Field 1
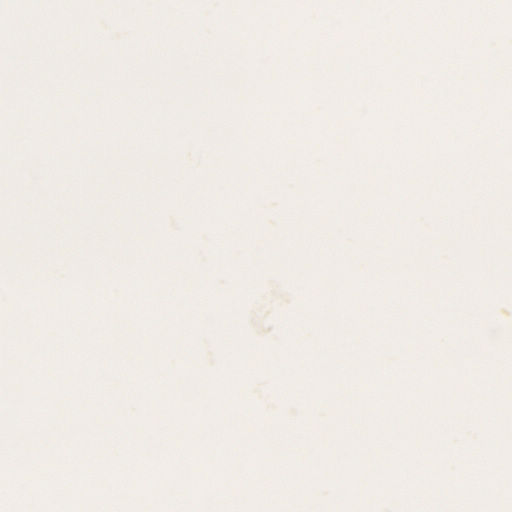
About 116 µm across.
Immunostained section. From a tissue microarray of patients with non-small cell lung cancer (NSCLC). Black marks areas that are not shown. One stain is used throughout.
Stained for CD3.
Labeled "background".
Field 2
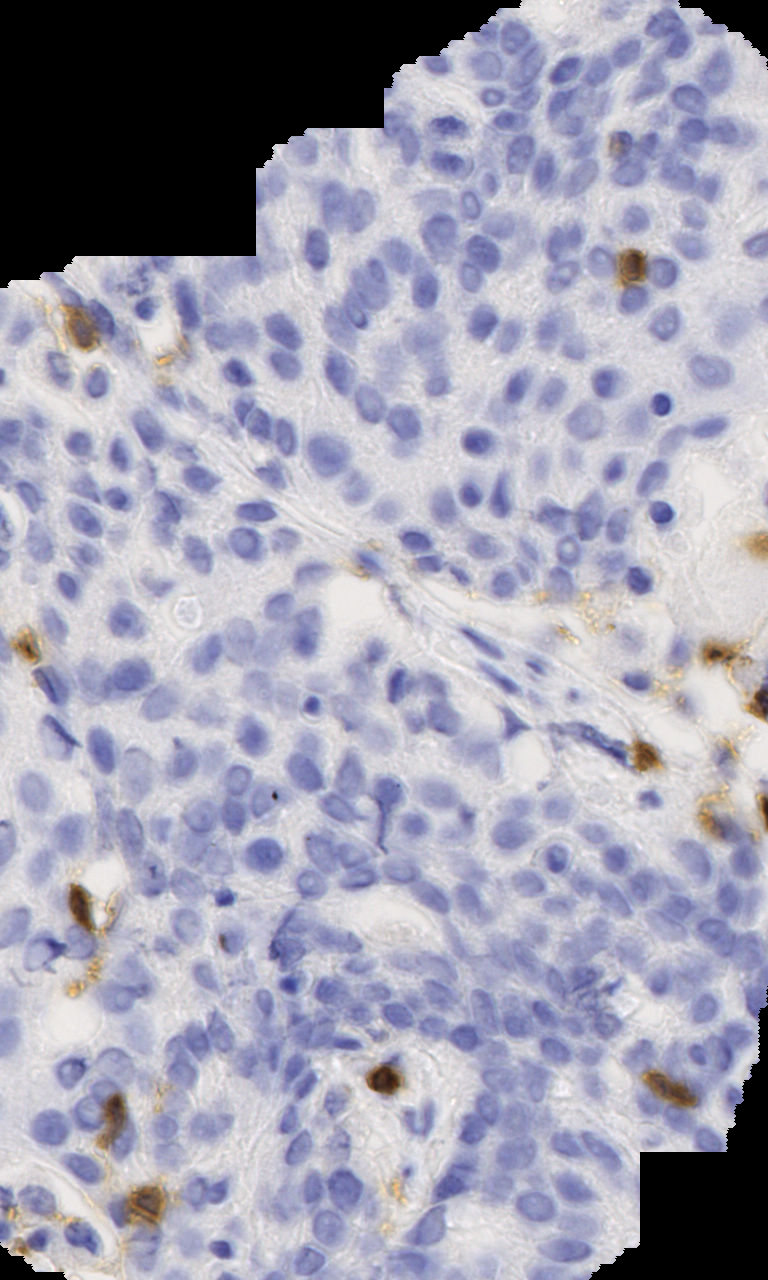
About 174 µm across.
This field shows tumor tissue.
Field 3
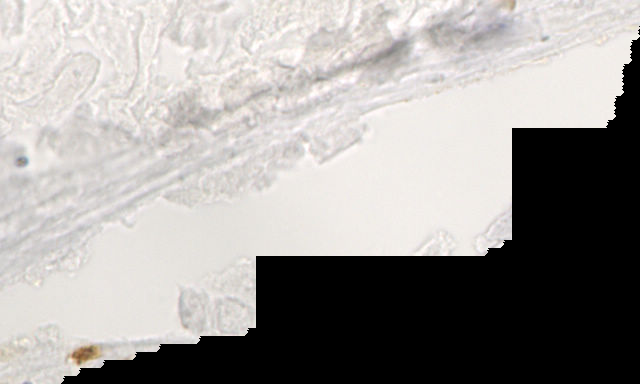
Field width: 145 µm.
This field shows necrotic tissue.
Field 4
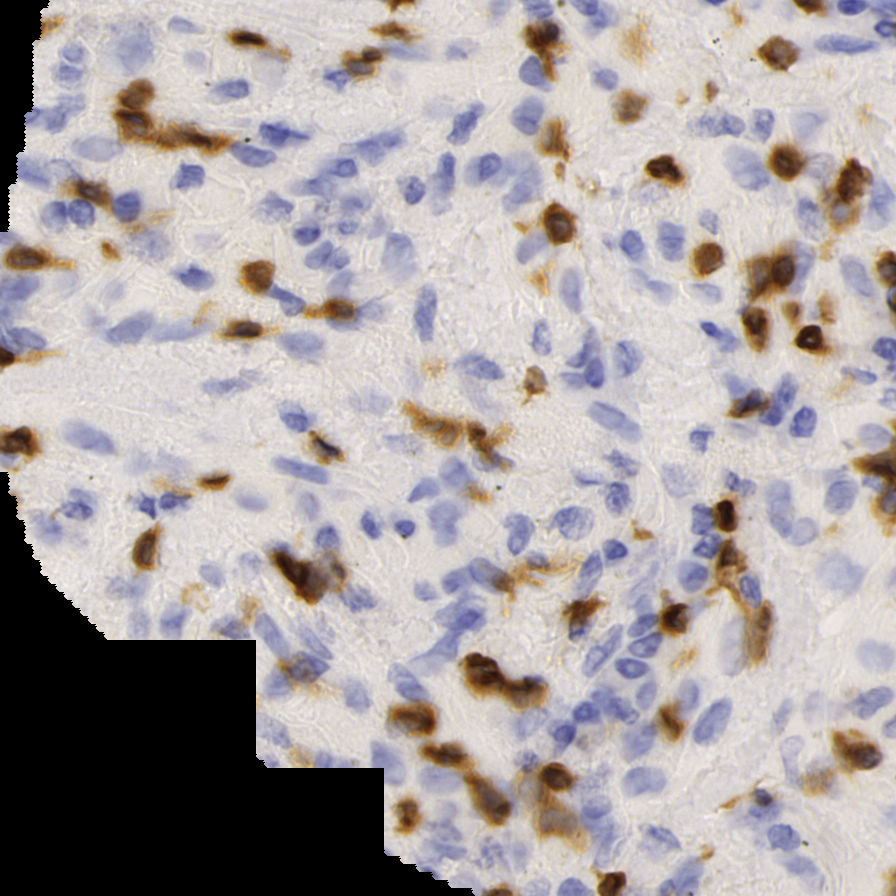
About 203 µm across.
The field consists mainly of immune cells.
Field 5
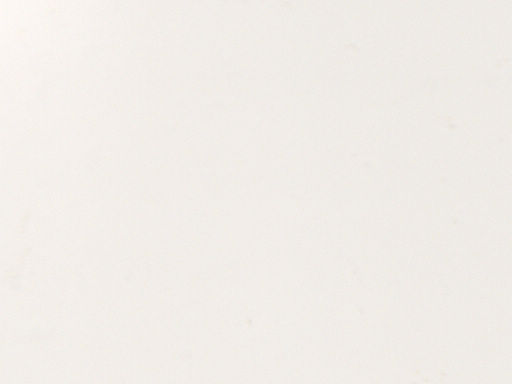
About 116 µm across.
Background.